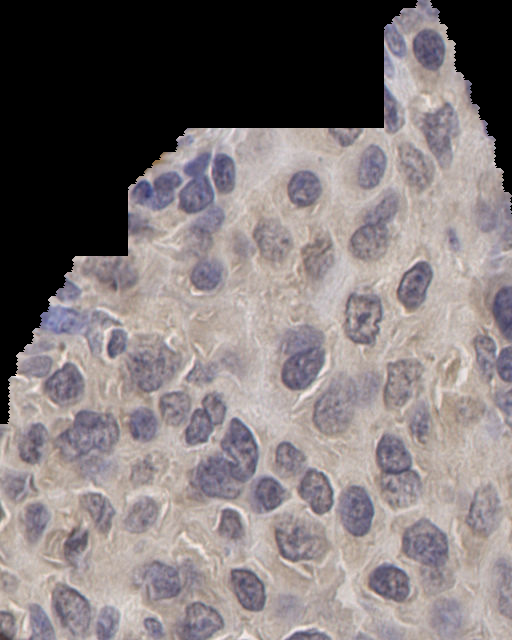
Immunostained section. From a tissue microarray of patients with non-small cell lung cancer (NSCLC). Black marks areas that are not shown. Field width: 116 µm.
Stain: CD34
Tissue: tumor